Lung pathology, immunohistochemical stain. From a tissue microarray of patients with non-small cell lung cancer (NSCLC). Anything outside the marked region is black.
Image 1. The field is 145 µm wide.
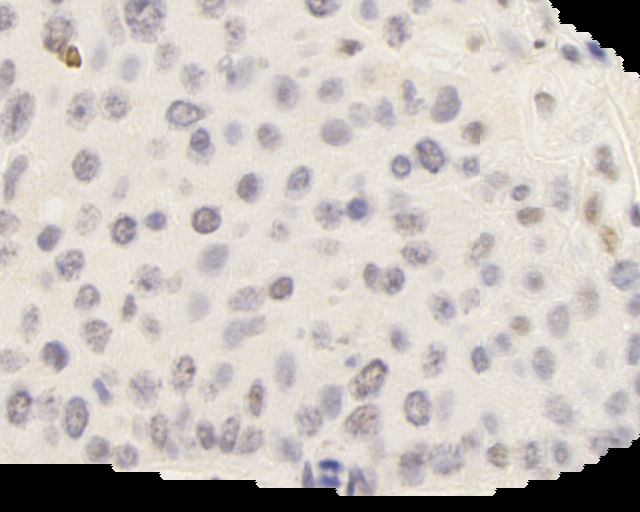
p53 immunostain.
Predominantly tumor.
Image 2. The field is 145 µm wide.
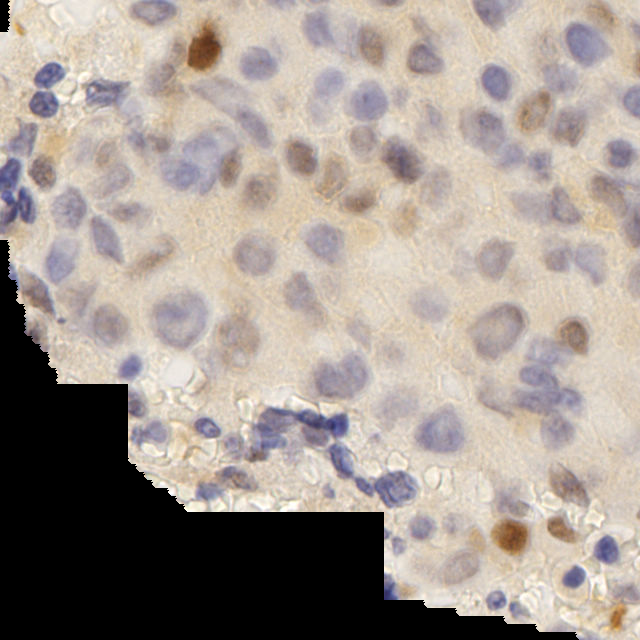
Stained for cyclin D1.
This field shows tumor.
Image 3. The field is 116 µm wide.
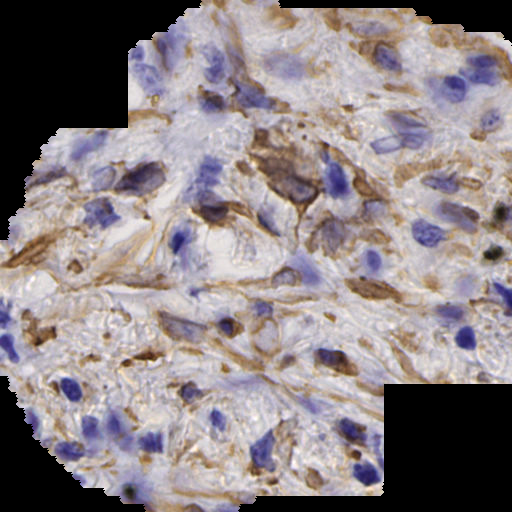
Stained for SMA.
The field consists mainly of stroma.